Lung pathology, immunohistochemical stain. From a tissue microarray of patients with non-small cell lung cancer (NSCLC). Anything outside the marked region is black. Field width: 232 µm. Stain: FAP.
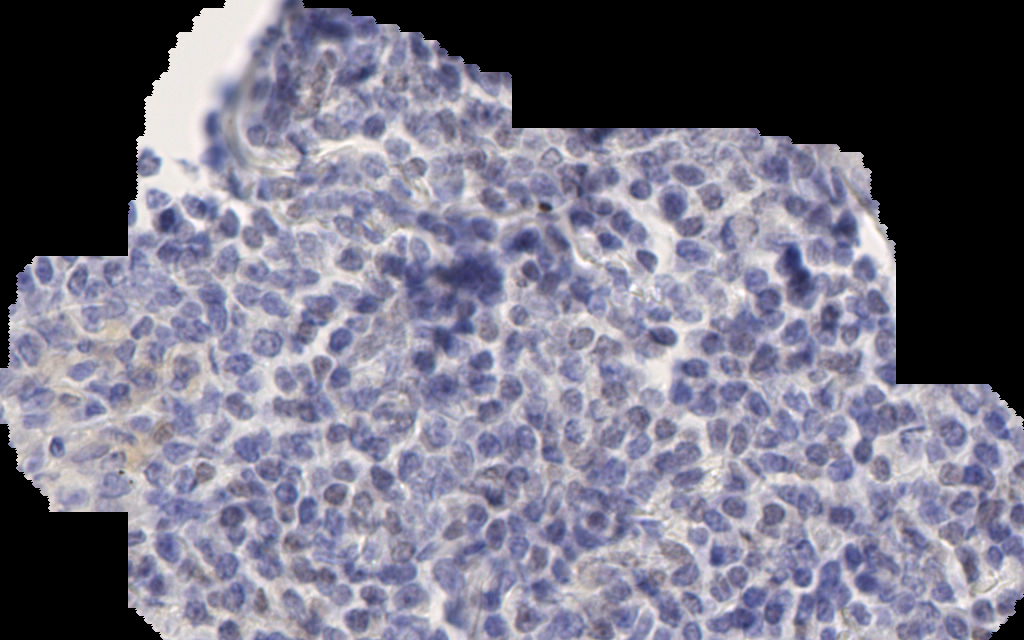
Tissue: immune cells